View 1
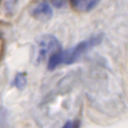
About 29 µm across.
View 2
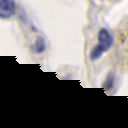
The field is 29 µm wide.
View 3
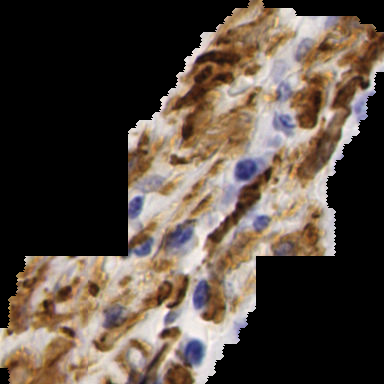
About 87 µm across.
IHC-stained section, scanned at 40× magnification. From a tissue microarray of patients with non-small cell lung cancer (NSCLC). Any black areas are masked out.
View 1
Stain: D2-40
Tissue: alveoli
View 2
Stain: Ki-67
Tissue: alveoli
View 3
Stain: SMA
Tissue: stroma